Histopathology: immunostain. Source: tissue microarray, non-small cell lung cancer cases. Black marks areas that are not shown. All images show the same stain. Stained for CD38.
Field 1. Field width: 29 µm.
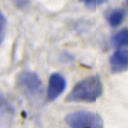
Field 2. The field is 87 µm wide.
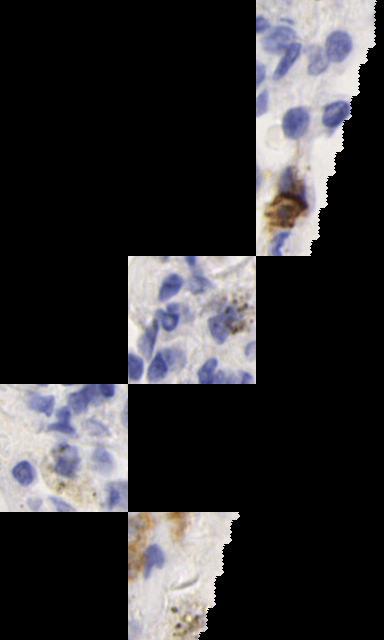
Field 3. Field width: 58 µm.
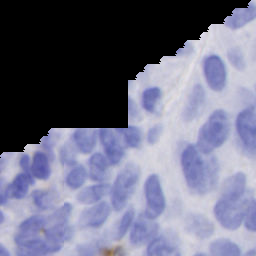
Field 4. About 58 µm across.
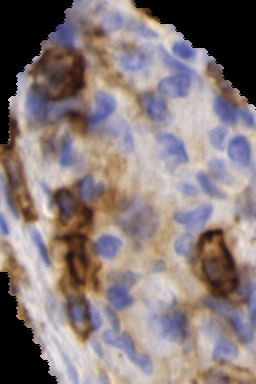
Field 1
Alveoli.
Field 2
The field consists mainly of alveoli.
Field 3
This field shows tumor cells.
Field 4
Tissue type: immune cells.